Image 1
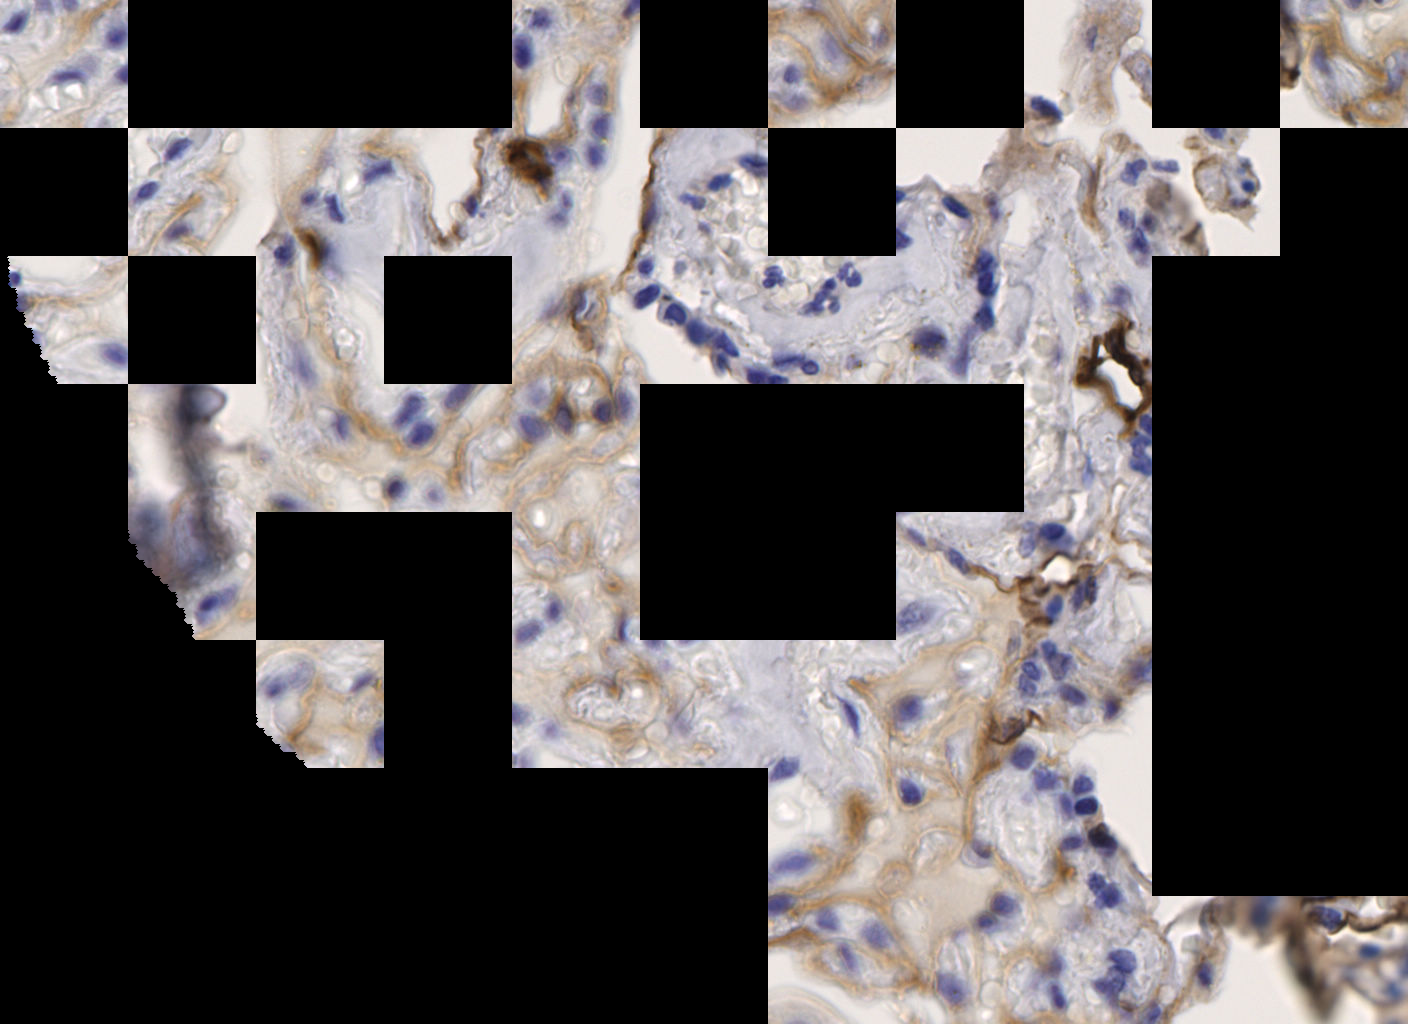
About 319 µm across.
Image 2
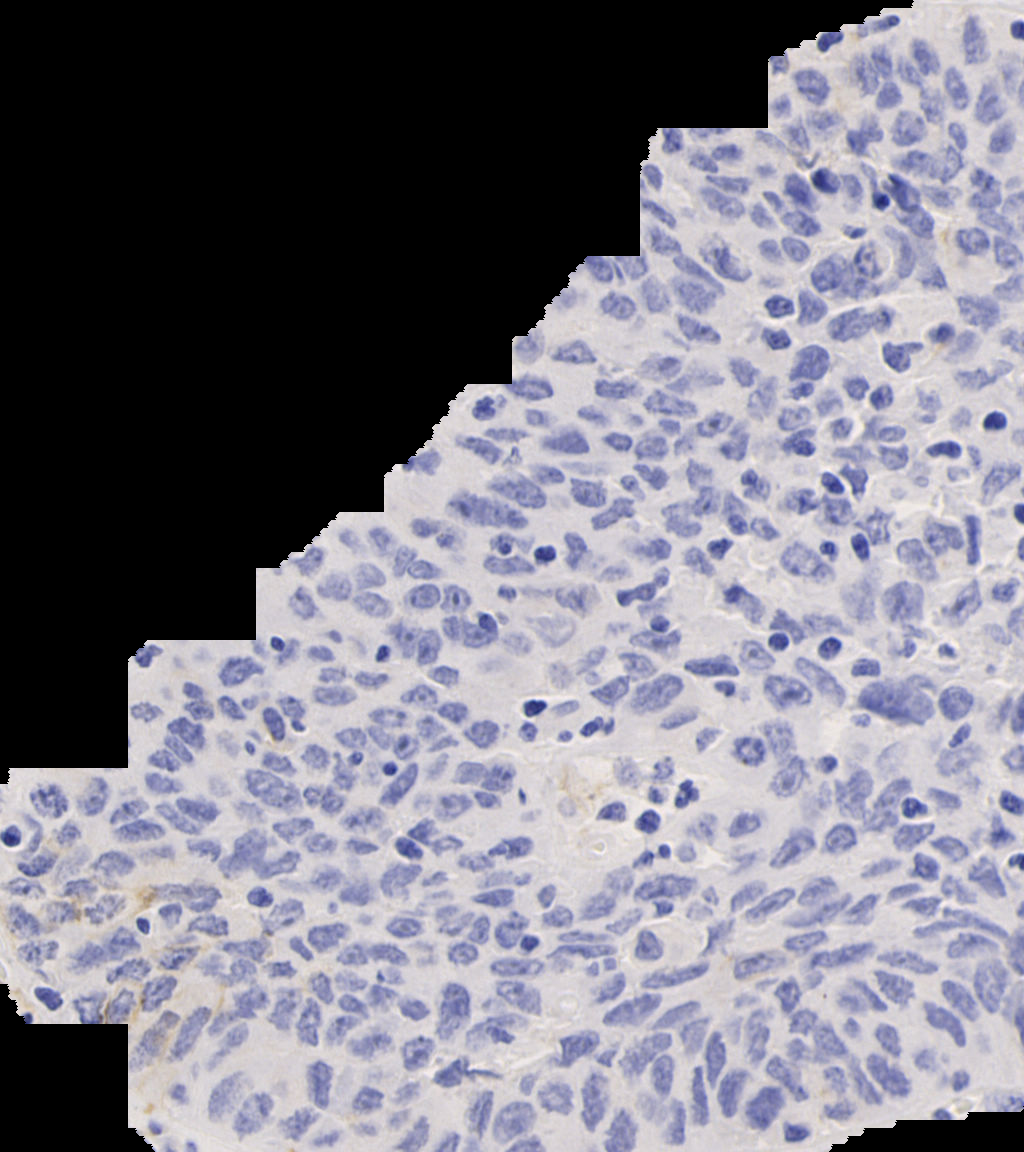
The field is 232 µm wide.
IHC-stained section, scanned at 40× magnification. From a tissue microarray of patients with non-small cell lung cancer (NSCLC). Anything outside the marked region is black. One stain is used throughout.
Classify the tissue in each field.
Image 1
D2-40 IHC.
Alveoli.
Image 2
Tumor.